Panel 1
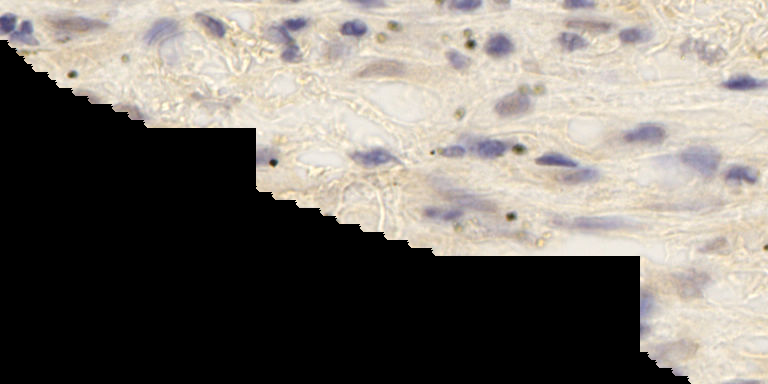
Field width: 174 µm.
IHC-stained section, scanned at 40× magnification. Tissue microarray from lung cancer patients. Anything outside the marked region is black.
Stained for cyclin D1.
{"tissue": "stroma"}
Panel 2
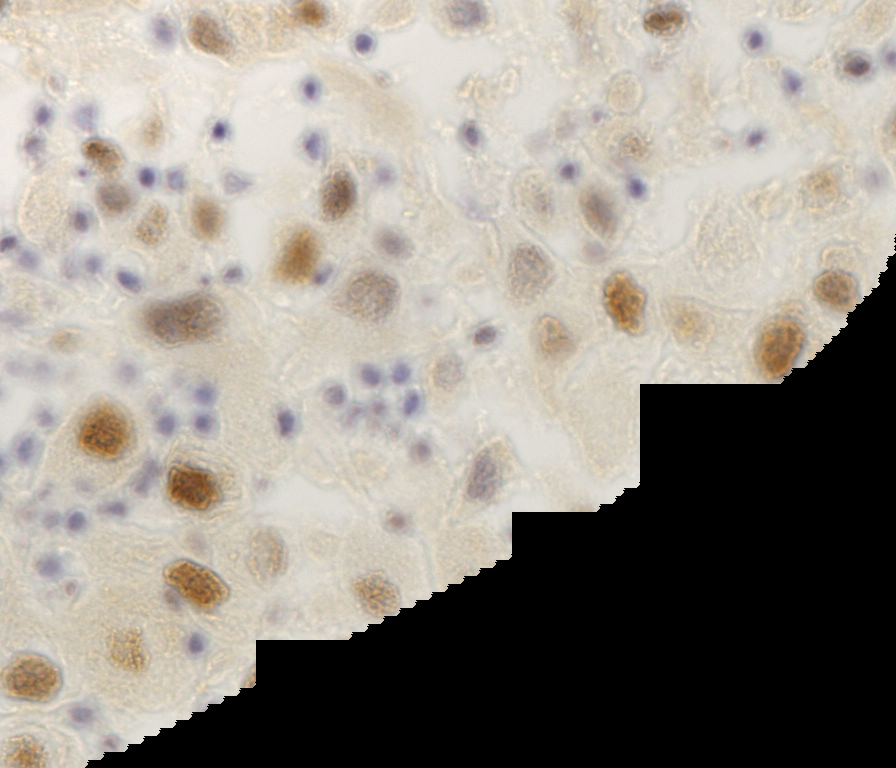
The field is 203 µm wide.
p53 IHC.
{"tissue": "tumor"}
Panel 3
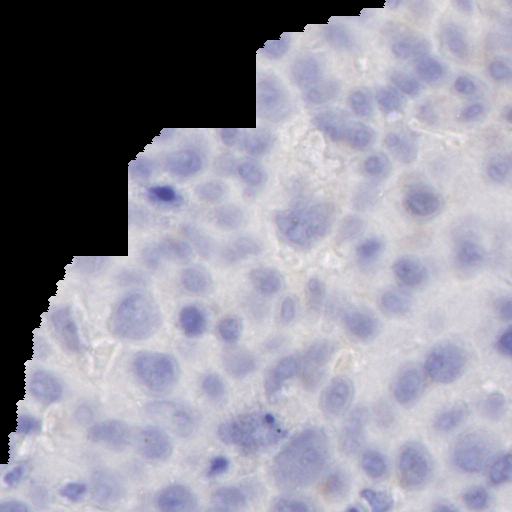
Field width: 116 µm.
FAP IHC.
{"tissue": "tumor"}